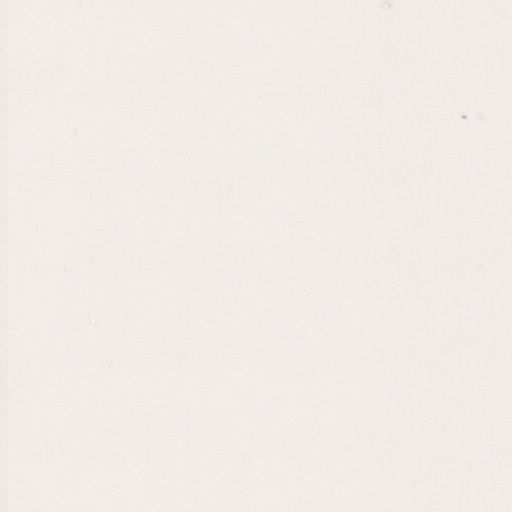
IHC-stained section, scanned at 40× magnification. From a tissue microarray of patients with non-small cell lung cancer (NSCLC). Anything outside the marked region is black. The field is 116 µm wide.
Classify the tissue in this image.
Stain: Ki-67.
Background.